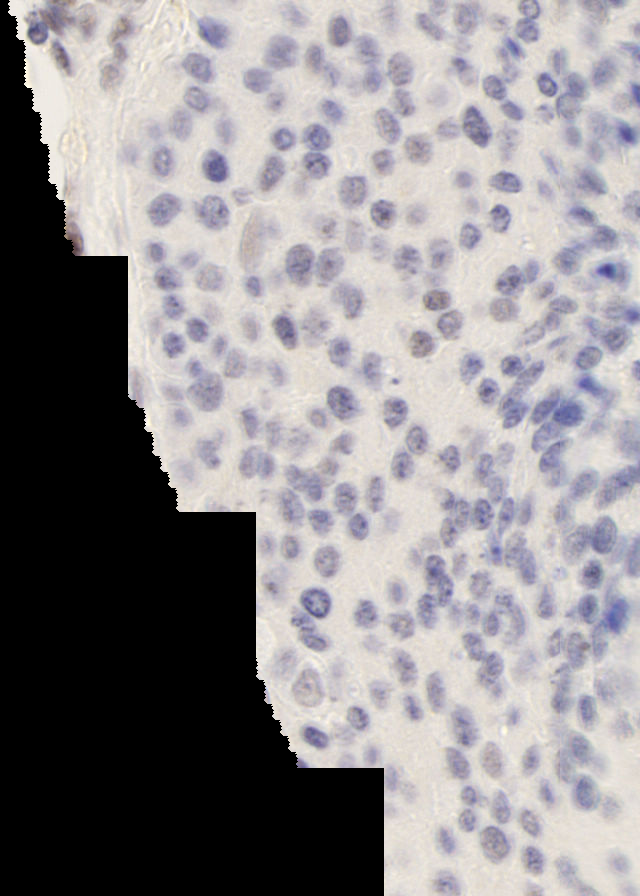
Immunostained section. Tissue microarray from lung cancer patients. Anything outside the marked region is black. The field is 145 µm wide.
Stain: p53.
The region was marked as tumor tissue.